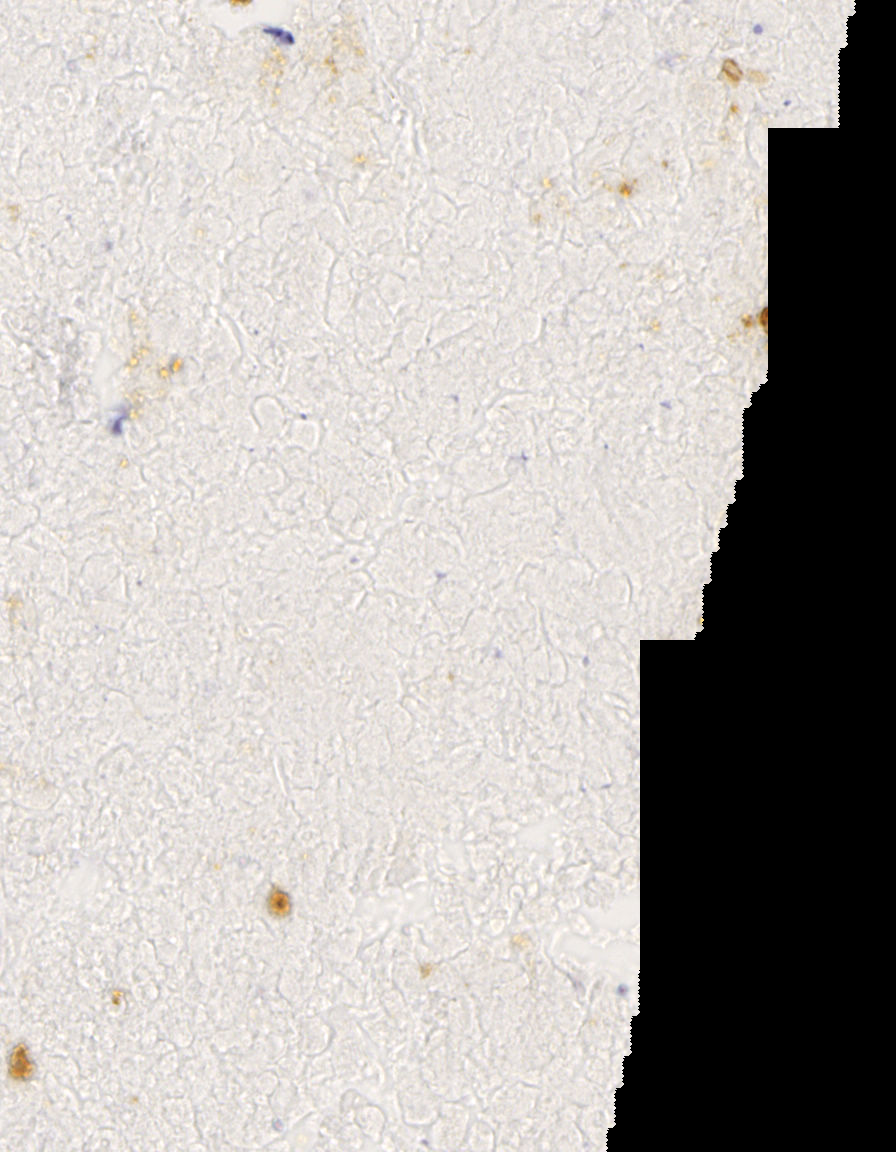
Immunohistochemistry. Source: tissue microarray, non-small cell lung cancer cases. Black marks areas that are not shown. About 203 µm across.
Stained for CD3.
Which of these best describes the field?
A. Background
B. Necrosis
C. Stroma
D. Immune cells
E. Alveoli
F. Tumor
B. Necrosis